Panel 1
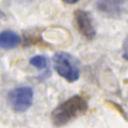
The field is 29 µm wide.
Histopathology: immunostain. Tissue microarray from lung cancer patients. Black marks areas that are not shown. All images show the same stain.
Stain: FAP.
Tissue type: alveoli.
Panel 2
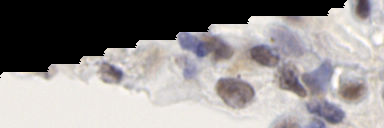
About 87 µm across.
Tissue type: alveoli.